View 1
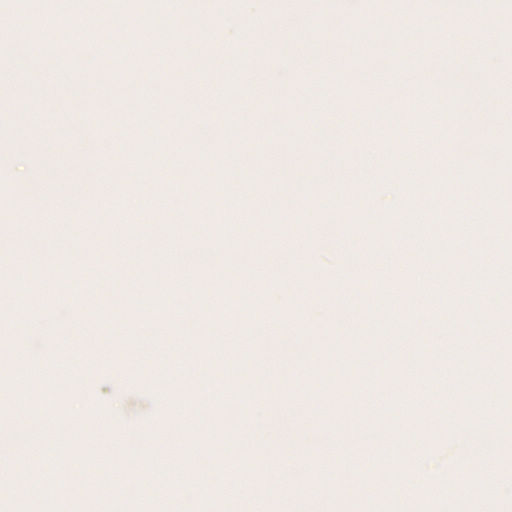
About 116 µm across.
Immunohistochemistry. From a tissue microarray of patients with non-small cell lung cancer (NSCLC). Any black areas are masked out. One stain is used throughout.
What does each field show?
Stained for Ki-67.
Background.
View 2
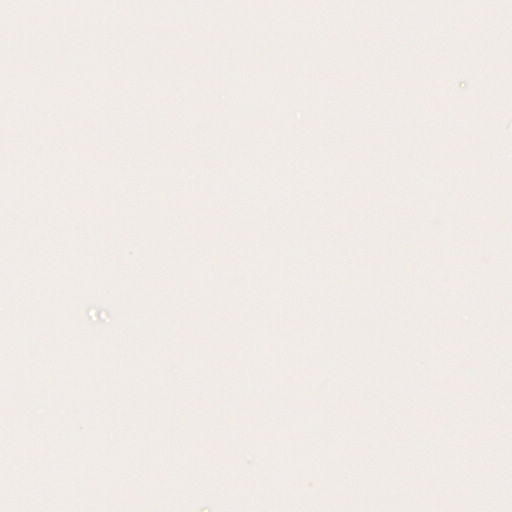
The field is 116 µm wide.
Background.
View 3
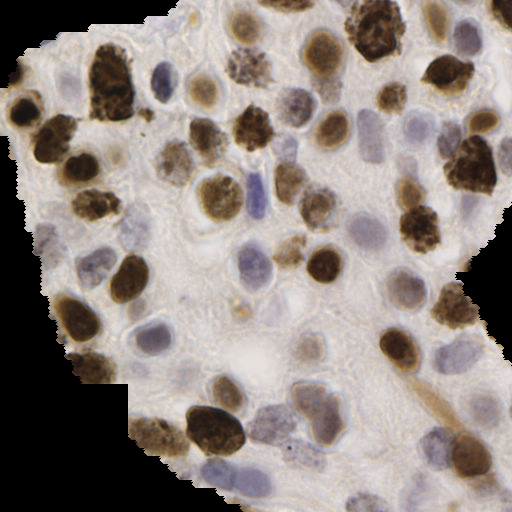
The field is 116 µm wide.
Tumor cells.
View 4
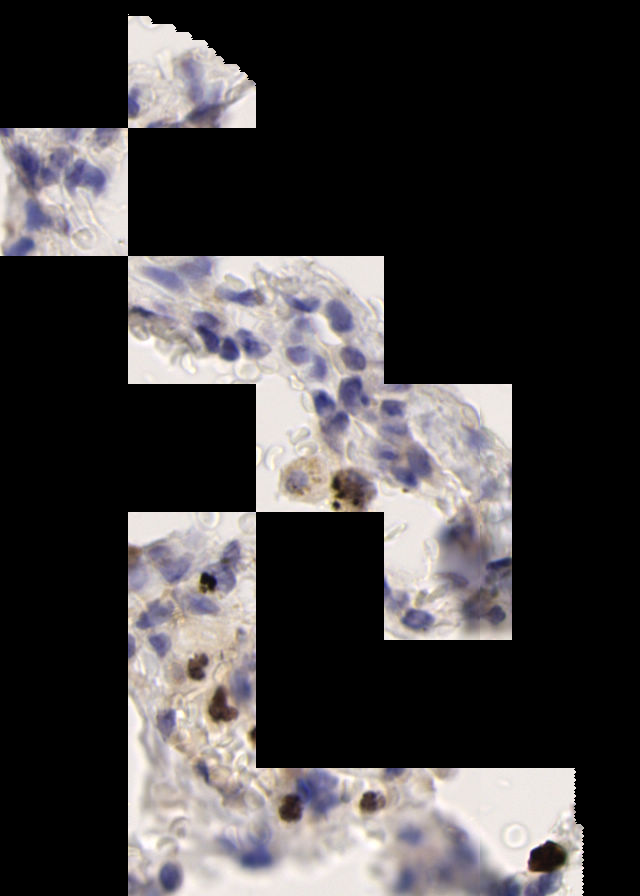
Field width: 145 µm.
Alveolar tissue.